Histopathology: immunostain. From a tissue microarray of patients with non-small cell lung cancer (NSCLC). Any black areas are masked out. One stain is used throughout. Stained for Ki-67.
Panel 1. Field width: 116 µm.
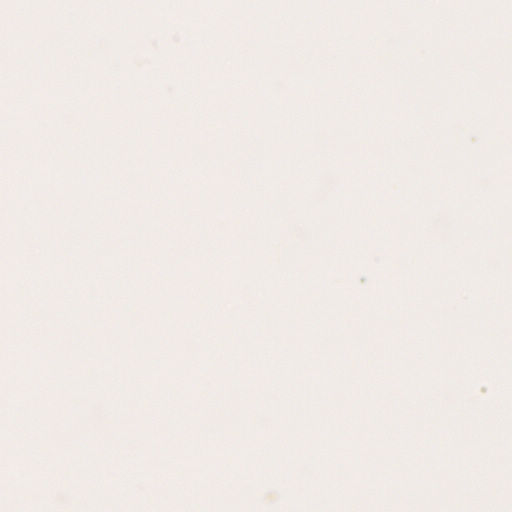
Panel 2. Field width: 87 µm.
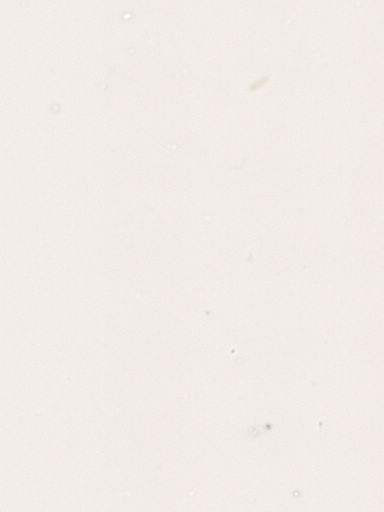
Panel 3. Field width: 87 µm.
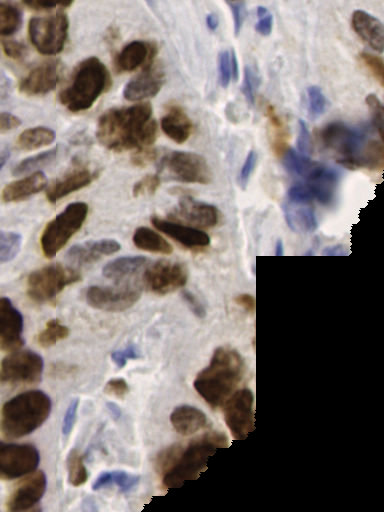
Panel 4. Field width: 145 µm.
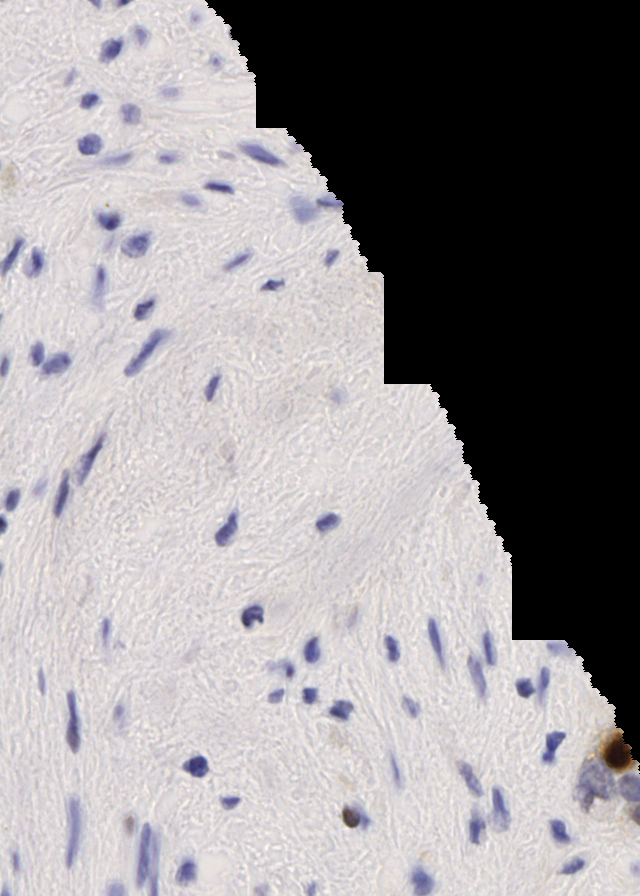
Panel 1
Tissue type: background.
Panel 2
Tissue type: background.
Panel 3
Tissue type: tumor.
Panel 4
The region was marked as stromal tissue.